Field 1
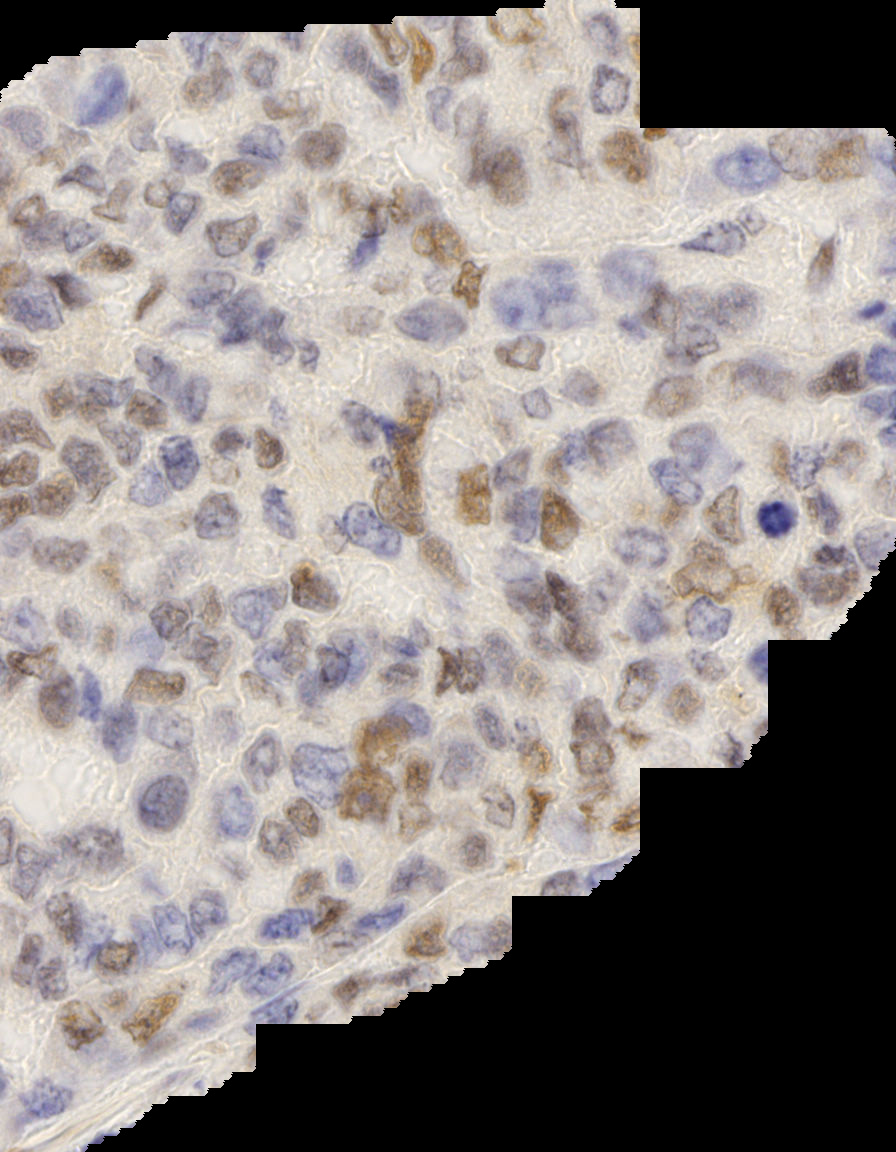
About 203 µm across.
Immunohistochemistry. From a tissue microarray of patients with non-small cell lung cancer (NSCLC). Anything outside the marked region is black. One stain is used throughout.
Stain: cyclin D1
Tissue: tumor
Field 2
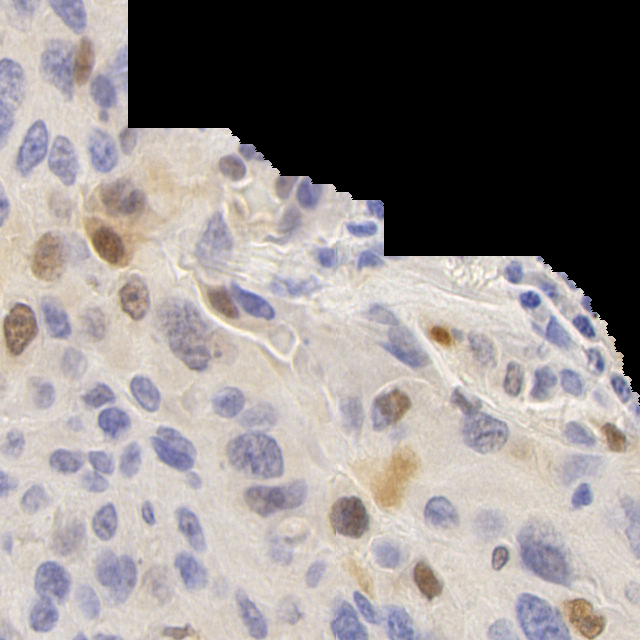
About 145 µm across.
Tissue: tumor
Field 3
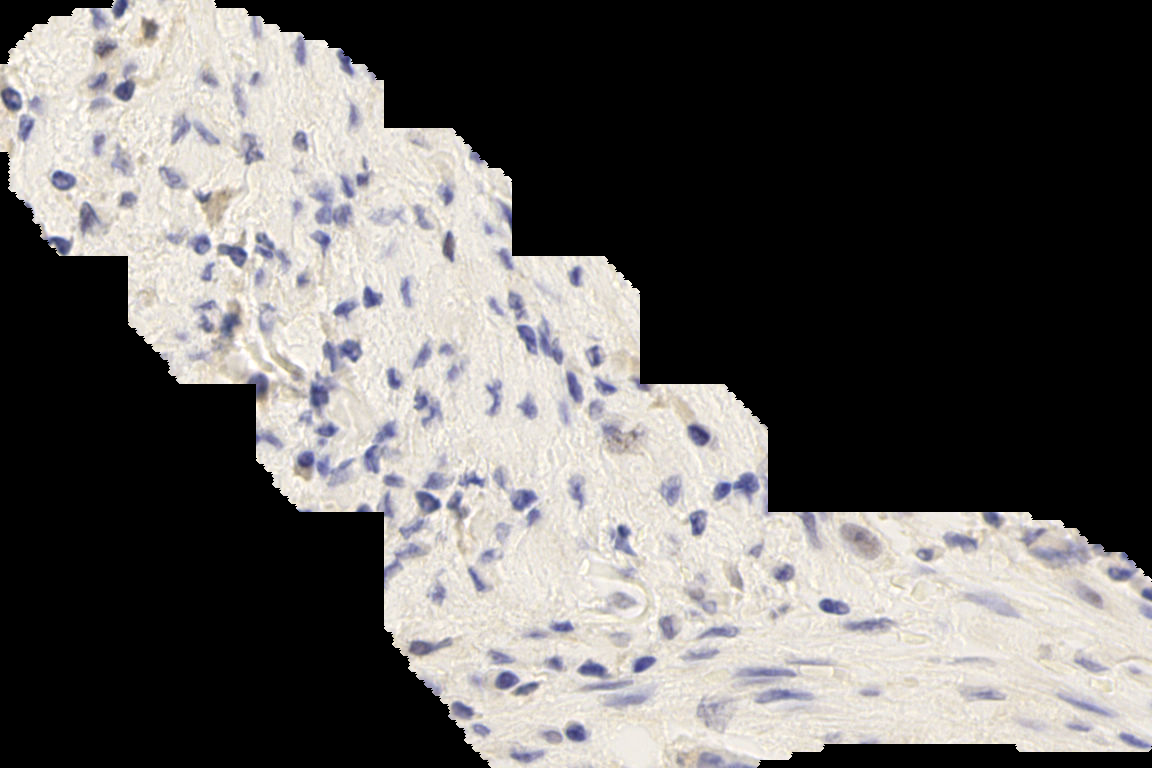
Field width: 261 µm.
Tissue: stroma